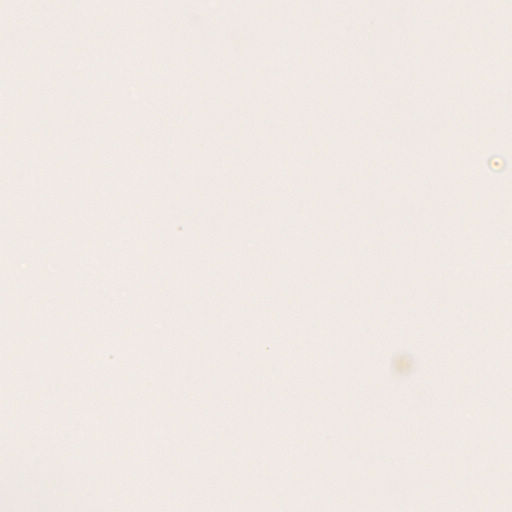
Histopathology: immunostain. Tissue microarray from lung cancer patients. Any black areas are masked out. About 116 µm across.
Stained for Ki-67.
Background.